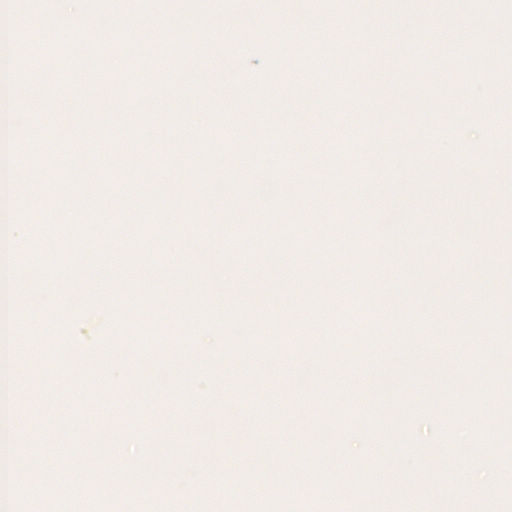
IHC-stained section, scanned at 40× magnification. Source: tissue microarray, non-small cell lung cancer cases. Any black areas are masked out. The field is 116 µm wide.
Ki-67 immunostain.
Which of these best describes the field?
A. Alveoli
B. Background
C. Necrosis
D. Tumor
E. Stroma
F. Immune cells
B. Background